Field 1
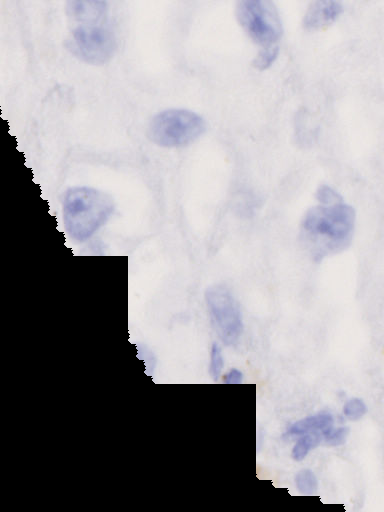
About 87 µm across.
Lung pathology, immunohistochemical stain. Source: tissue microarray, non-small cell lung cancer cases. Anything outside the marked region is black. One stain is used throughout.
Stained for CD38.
The field consists mainly of tumor.
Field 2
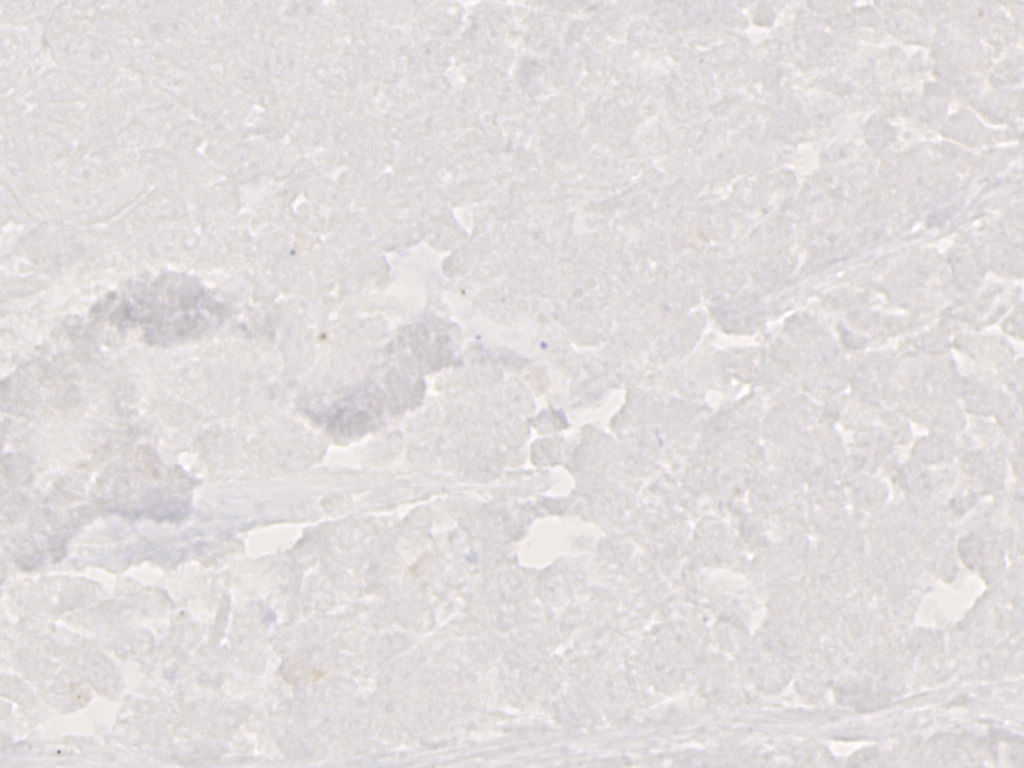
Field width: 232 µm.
The region was marked as necrosis.